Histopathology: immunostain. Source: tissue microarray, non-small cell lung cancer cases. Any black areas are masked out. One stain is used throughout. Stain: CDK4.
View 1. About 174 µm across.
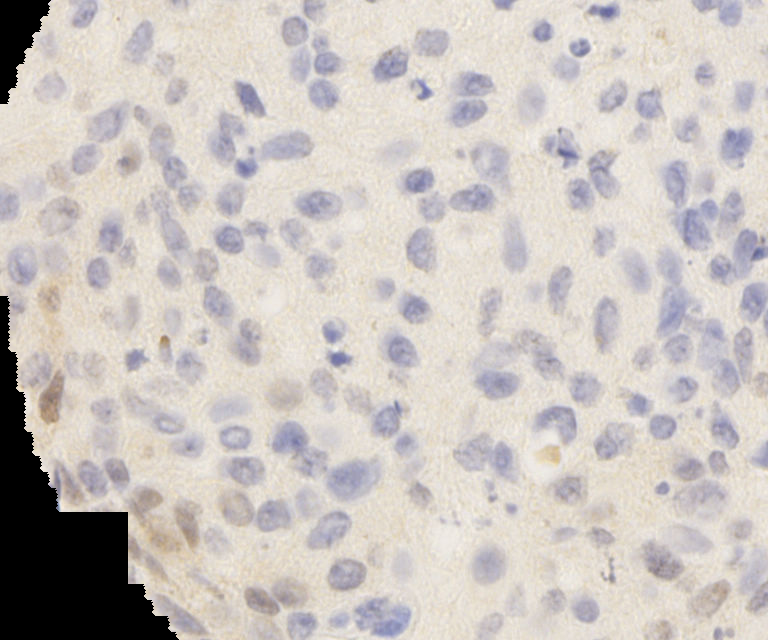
Tissue: tumor
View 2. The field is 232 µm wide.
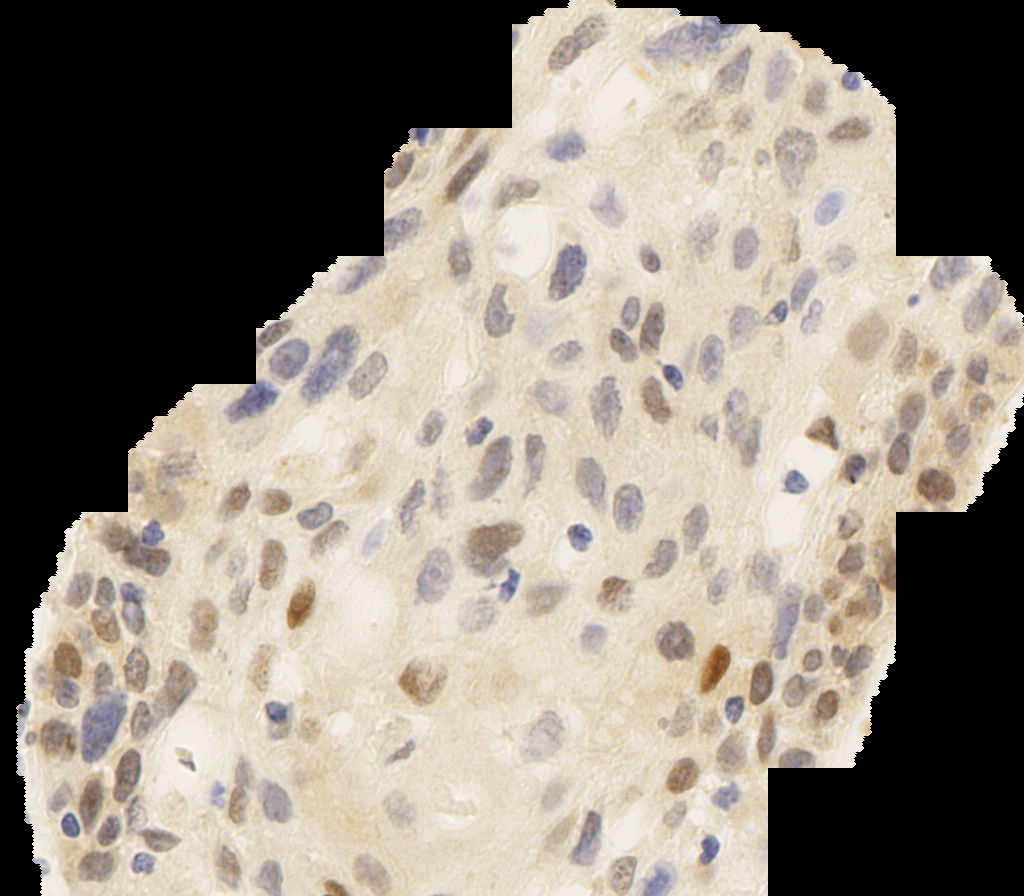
Tissue: tumor
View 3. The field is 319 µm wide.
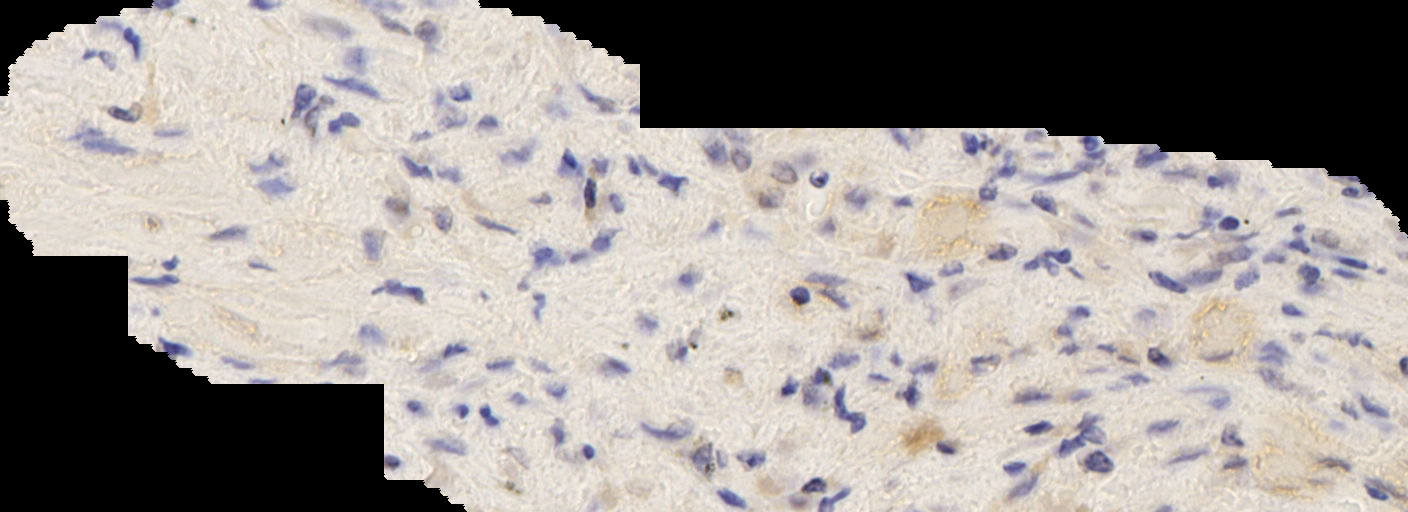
Tissue: stroma
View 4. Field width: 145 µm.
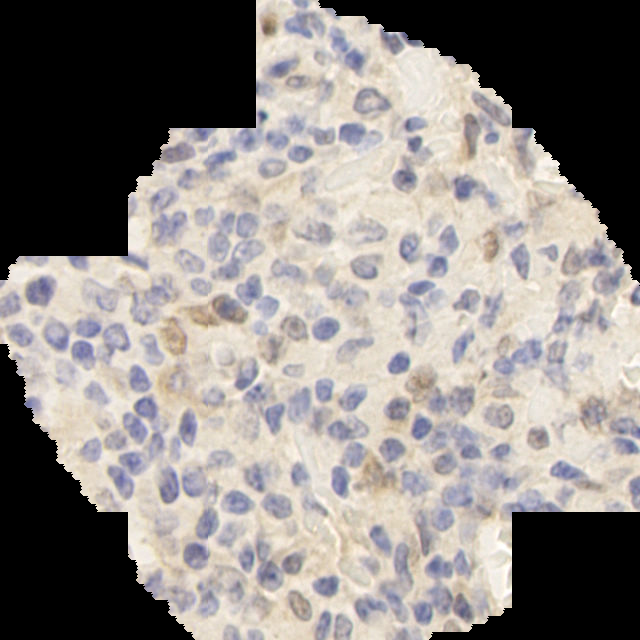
Tissue: immune cells